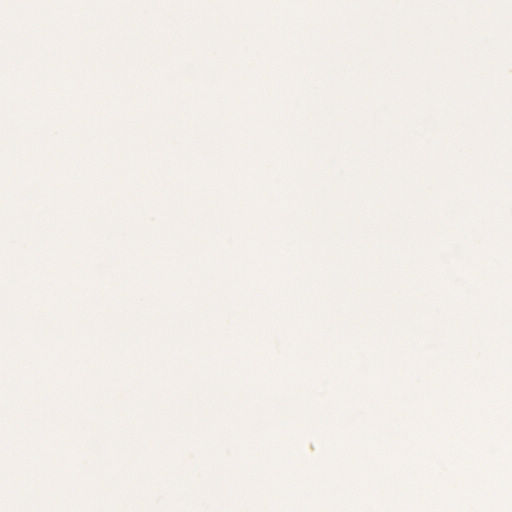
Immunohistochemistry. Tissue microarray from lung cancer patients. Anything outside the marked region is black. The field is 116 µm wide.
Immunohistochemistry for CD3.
Background.